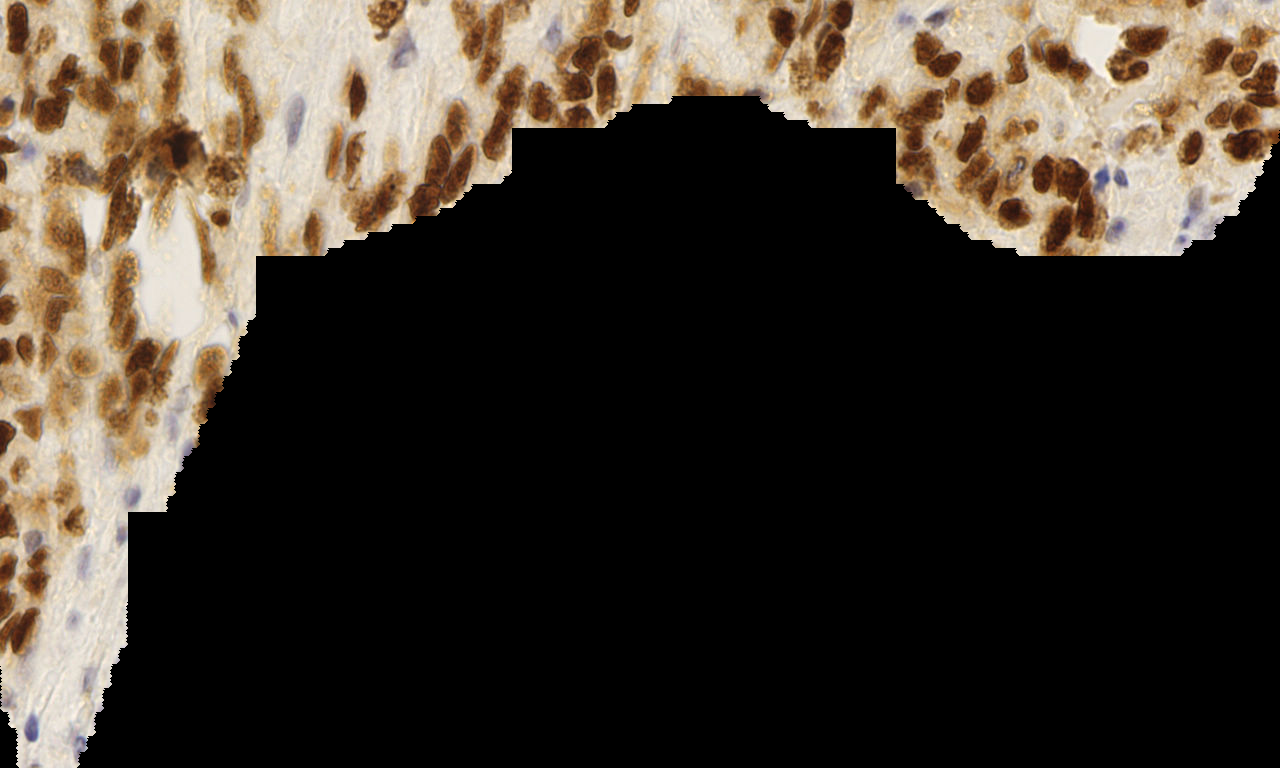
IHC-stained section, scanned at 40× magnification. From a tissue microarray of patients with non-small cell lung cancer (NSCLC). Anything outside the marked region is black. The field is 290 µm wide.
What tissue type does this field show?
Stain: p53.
Tumor.